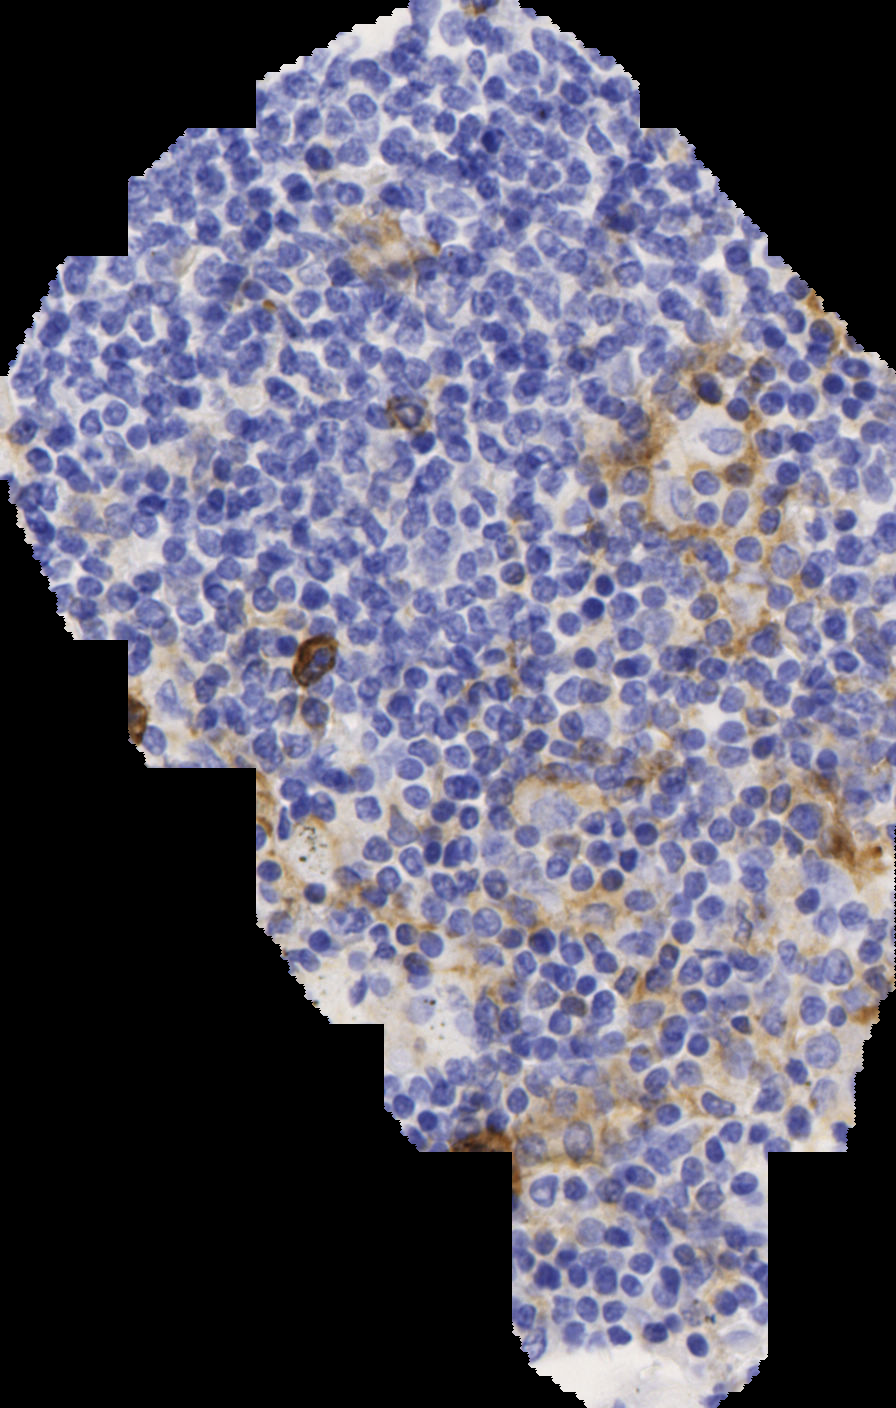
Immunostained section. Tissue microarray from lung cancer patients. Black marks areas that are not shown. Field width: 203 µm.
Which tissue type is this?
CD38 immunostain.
Immune cells.